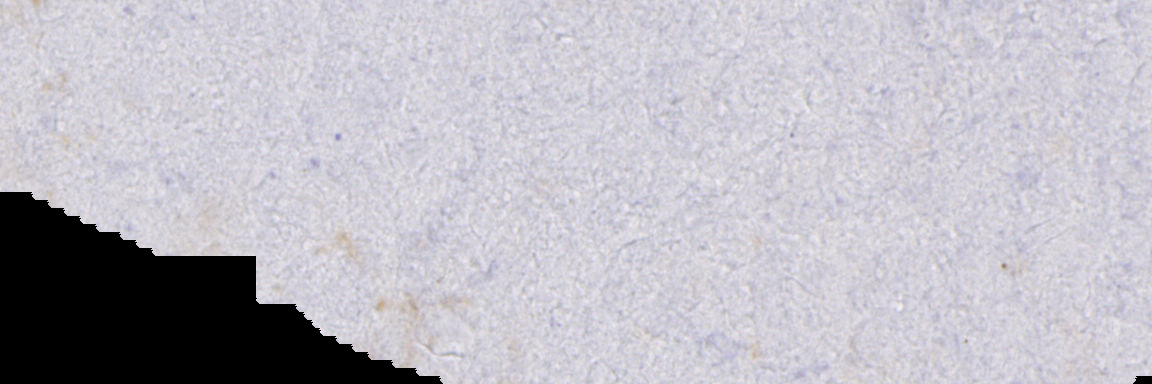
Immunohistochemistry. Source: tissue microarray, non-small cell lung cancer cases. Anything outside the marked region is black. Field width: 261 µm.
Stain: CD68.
{"tissue": "necrosis"}